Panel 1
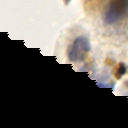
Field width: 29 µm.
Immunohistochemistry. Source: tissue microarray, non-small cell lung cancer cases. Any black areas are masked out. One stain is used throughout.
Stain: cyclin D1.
{"tissue": "alveoli"}
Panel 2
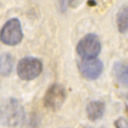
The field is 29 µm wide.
{"tissue": "alveoli"}
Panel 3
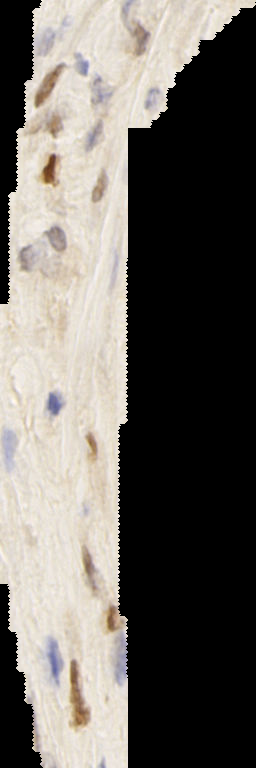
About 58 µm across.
{"tissue": "stroma"}